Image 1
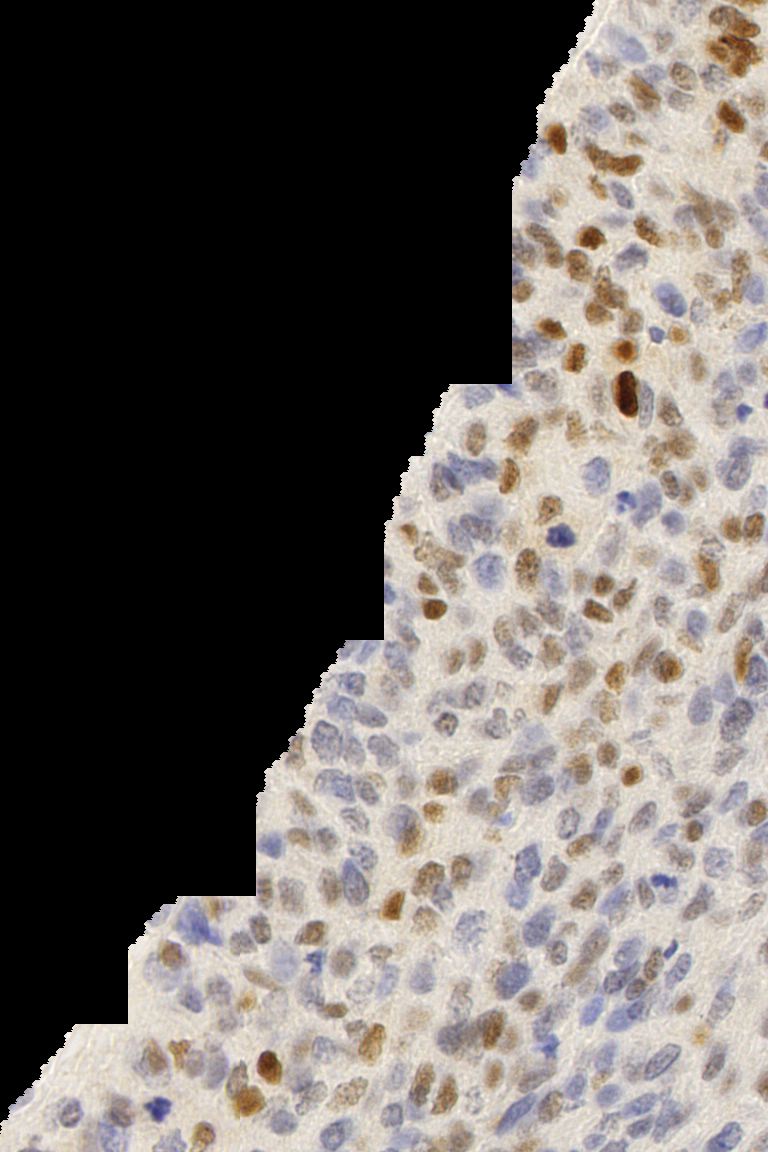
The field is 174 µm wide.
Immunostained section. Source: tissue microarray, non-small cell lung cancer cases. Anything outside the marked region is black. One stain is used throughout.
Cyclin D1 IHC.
{"tissue": "tumor"}
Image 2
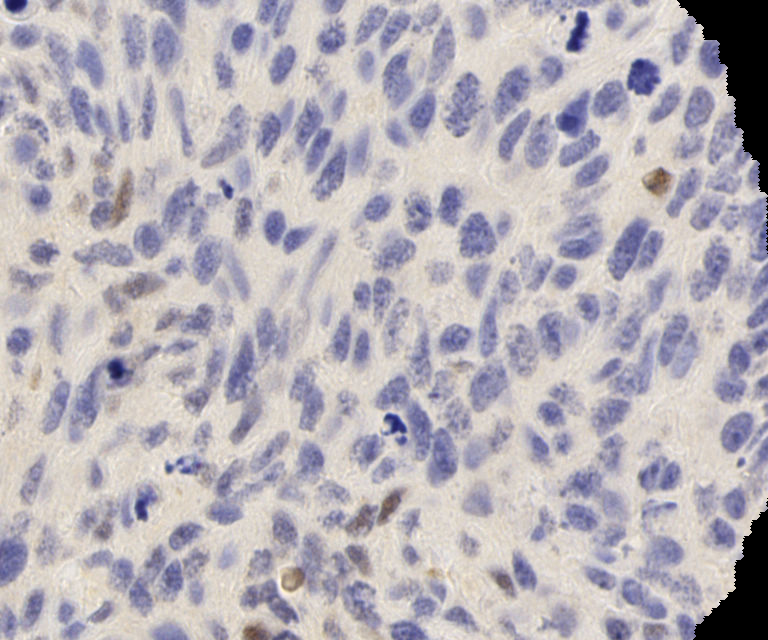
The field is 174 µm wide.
{"tissue": "tumor"}
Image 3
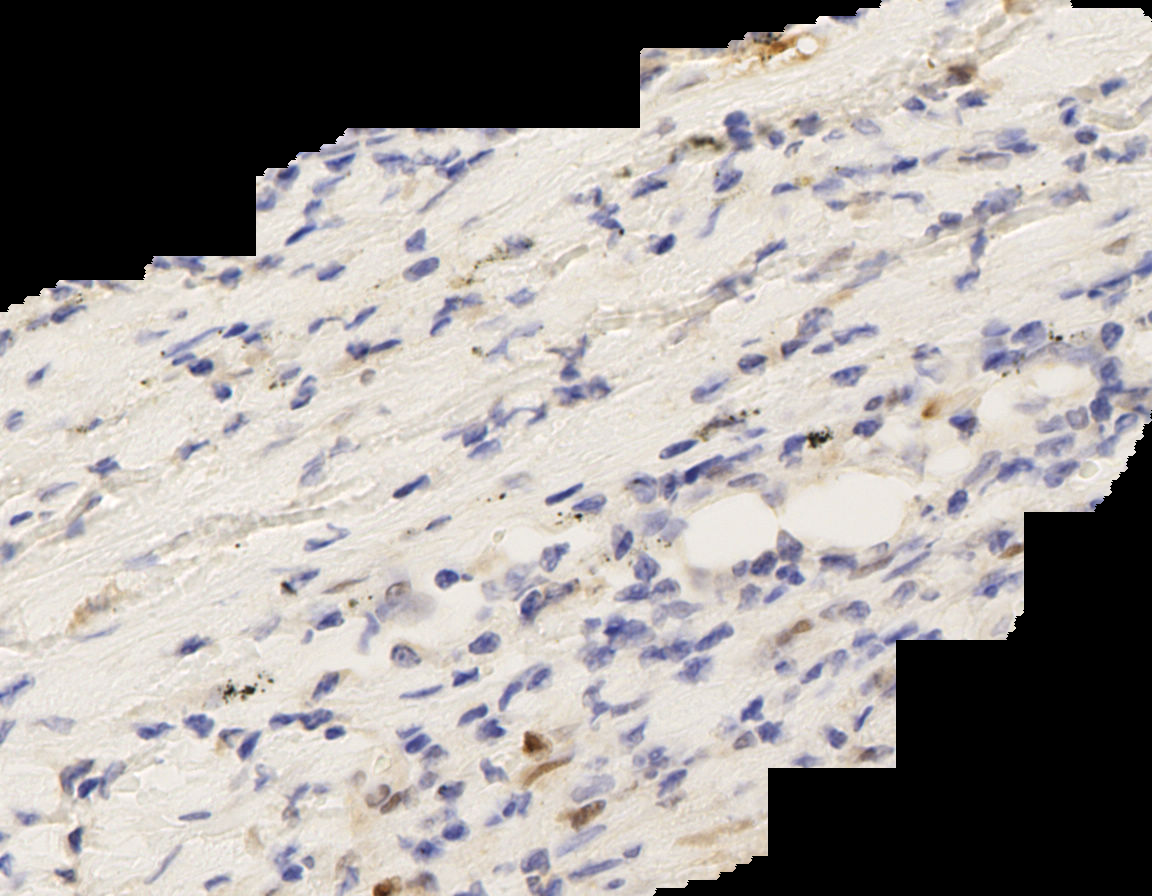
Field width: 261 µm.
{"tissue": "stroma"}
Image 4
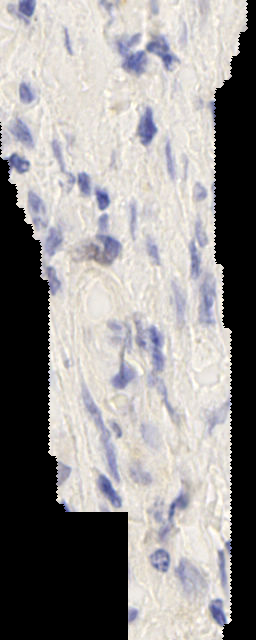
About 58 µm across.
{"tissue": "stroma"}